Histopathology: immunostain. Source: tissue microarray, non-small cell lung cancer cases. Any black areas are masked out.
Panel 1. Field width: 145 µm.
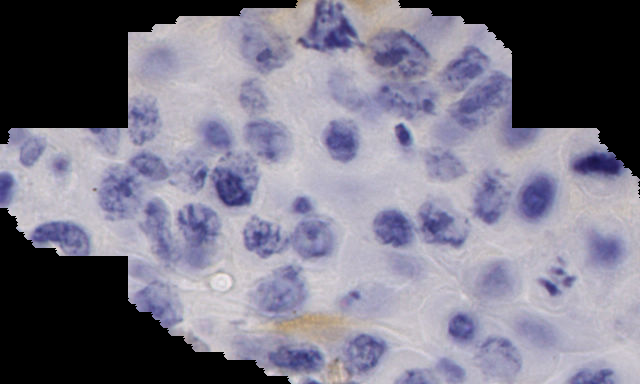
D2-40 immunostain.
Predominantly tumor.
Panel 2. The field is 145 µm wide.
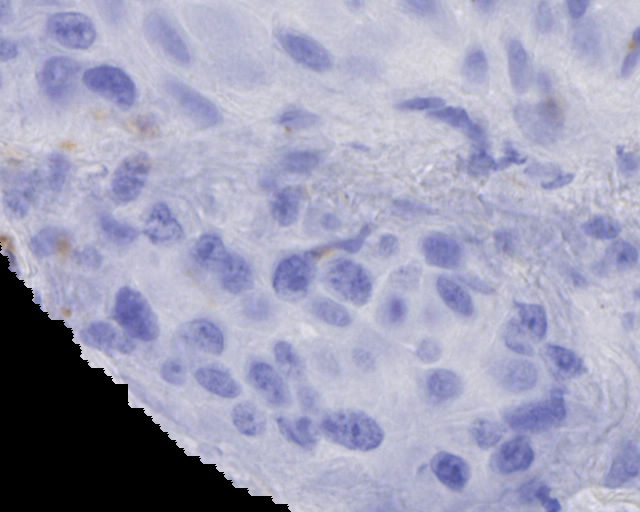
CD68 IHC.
Tumor.